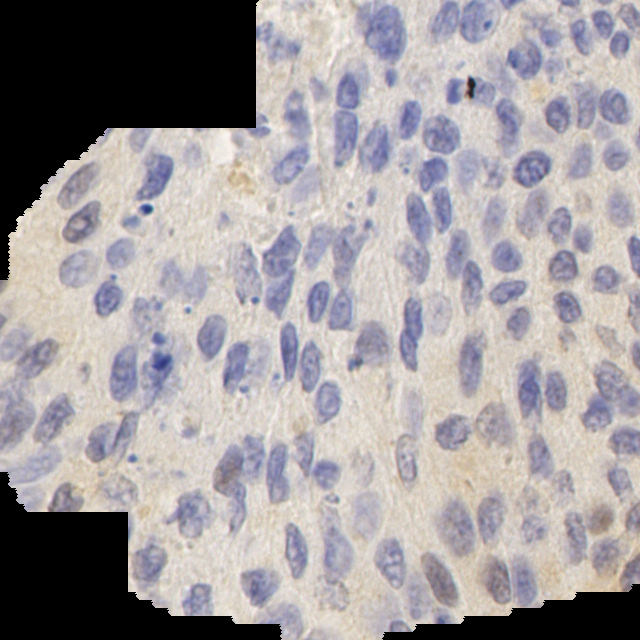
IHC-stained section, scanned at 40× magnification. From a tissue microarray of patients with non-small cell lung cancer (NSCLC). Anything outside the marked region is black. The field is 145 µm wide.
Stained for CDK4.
Predominantly tumor tissue.